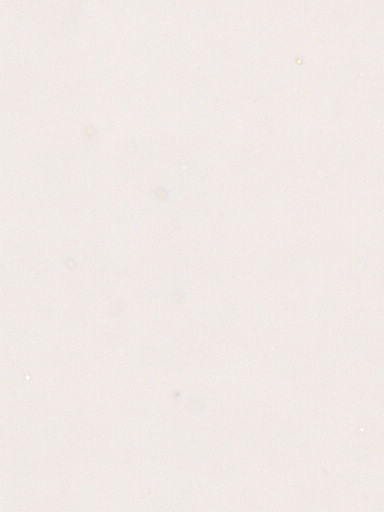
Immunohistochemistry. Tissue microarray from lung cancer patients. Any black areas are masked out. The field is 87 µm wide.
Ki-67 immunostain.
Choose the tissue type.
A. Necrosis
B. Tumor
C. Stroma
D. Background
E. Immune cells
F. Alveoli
D. Background